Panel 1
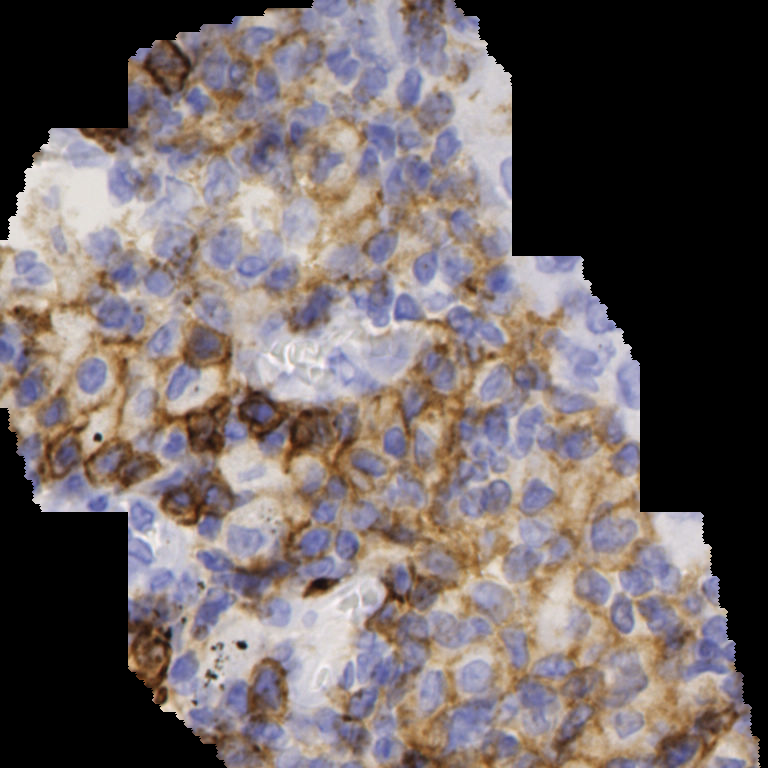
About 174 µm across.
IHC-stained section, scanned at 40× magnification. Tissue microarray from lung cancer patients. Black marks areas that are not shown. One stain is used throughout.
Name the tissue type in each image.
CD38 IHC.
Immune cells.
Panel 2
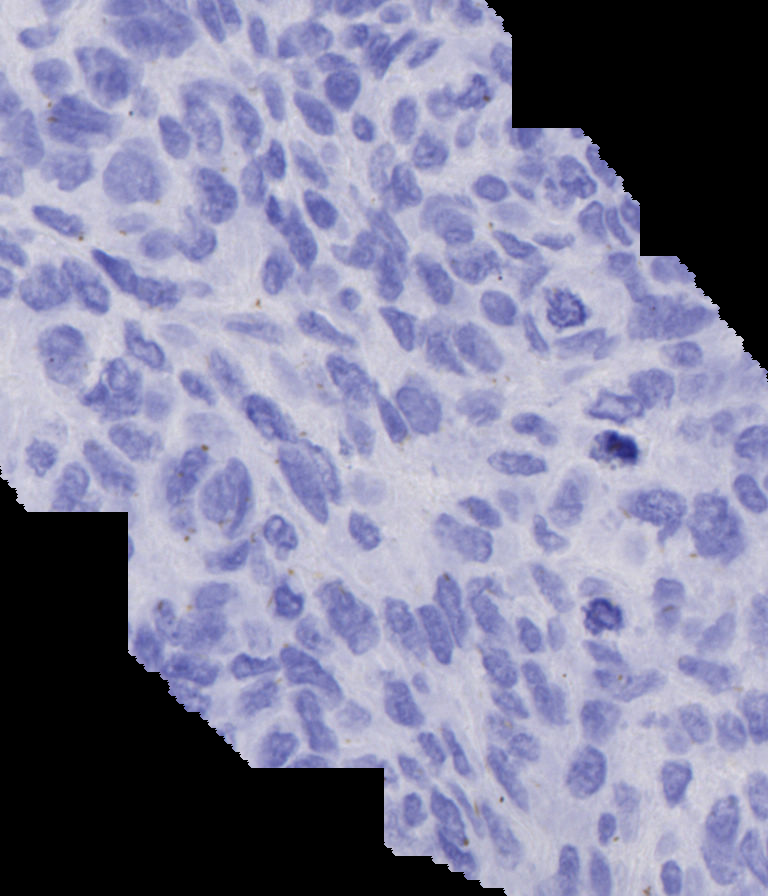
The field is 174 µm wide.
Tumor cells.
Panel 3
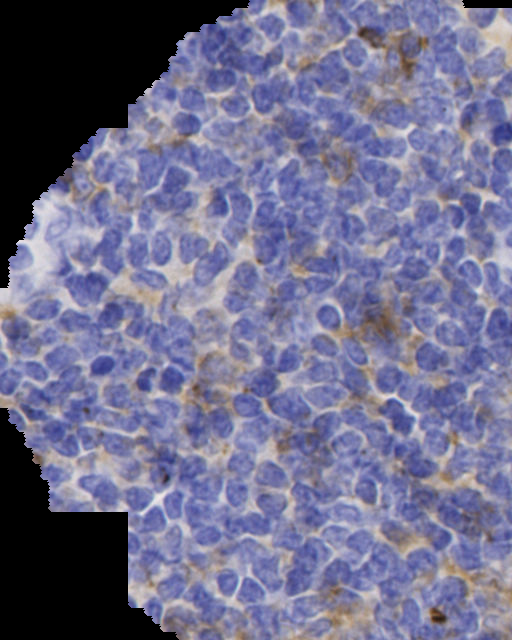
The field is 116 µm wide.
Immune cells.
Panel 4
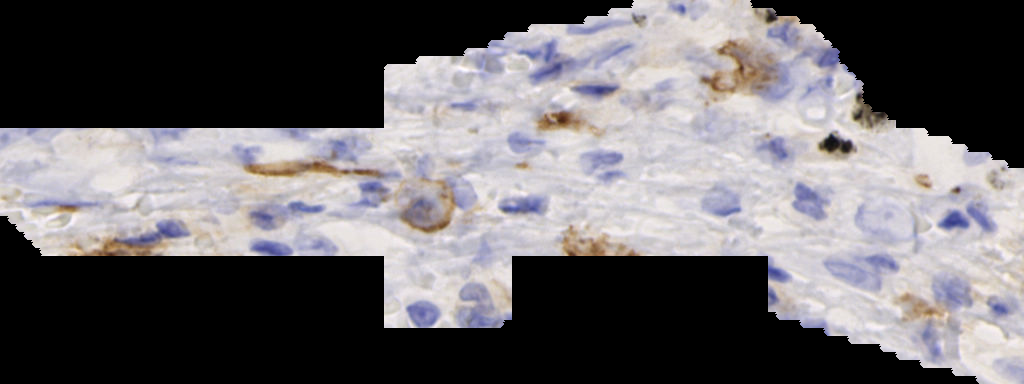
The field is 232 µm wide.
Stroma.